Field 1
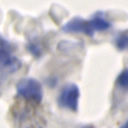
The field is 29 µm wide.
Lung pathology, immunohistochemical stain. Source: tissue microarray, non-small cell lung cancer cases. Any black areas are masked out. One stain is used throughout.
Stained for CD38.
The field consists mainly of alveolar tissue.
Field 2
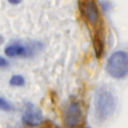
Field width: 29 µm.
Predominantly alveolar tissue.